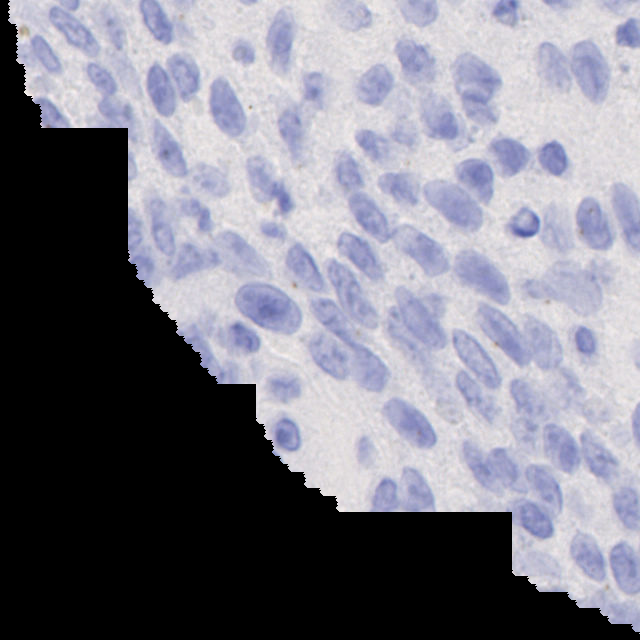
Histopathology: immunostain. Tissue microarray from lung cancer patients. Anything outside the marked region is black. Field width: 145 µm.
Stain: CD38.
{"tissue": "tumor"}